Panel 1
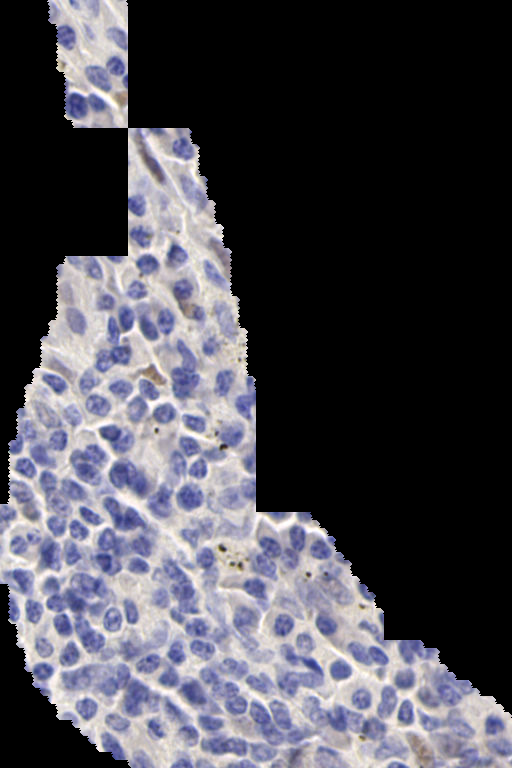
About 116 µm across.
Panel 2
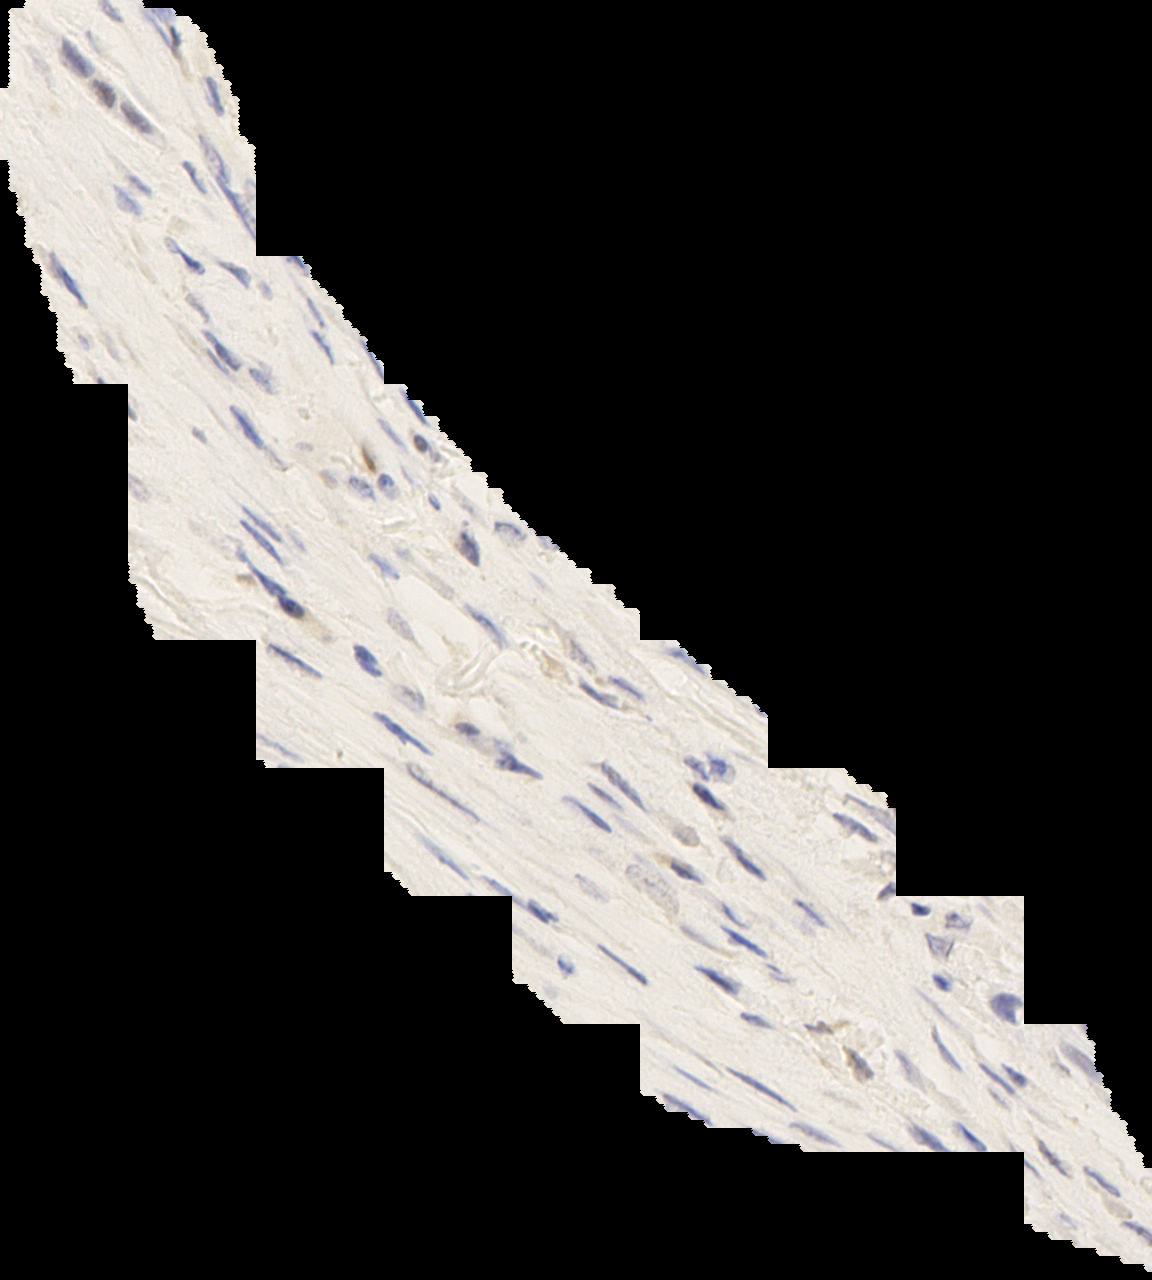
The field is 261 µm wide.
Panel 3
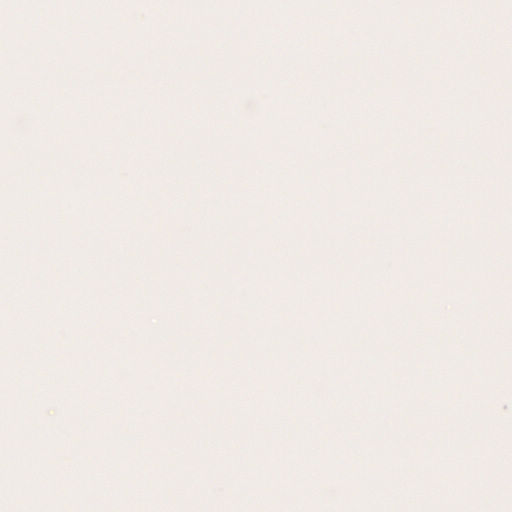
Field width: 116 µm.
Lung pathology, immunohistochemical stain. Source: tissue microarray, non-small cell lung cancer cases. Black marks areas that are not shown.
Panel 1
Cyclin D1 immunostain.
The field consists mainly of stroma.
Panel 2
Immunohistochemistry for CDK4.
Stroma.
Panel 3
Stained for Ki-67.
Labeled "background".